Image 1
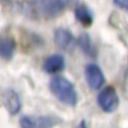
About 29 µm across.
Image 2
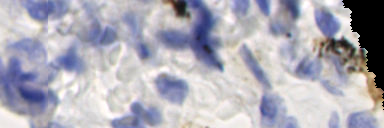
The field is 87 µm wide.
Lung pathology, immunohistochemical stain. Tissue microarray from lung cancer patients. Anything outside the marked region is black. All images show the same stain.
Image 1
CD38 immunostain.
The region was marked as alveoli.
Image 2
Alveoli.